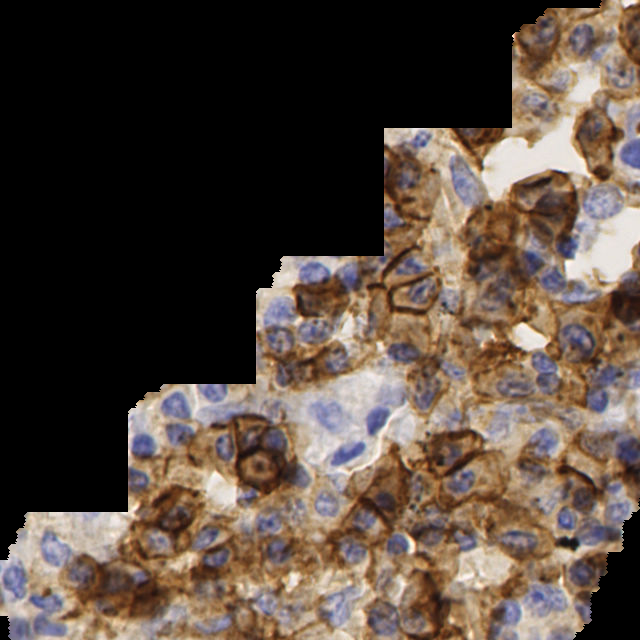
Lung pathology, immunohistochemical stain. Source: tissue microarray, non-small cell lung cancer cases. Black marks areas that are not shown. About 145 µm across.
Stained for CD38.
{"tissue": "immune cells"}